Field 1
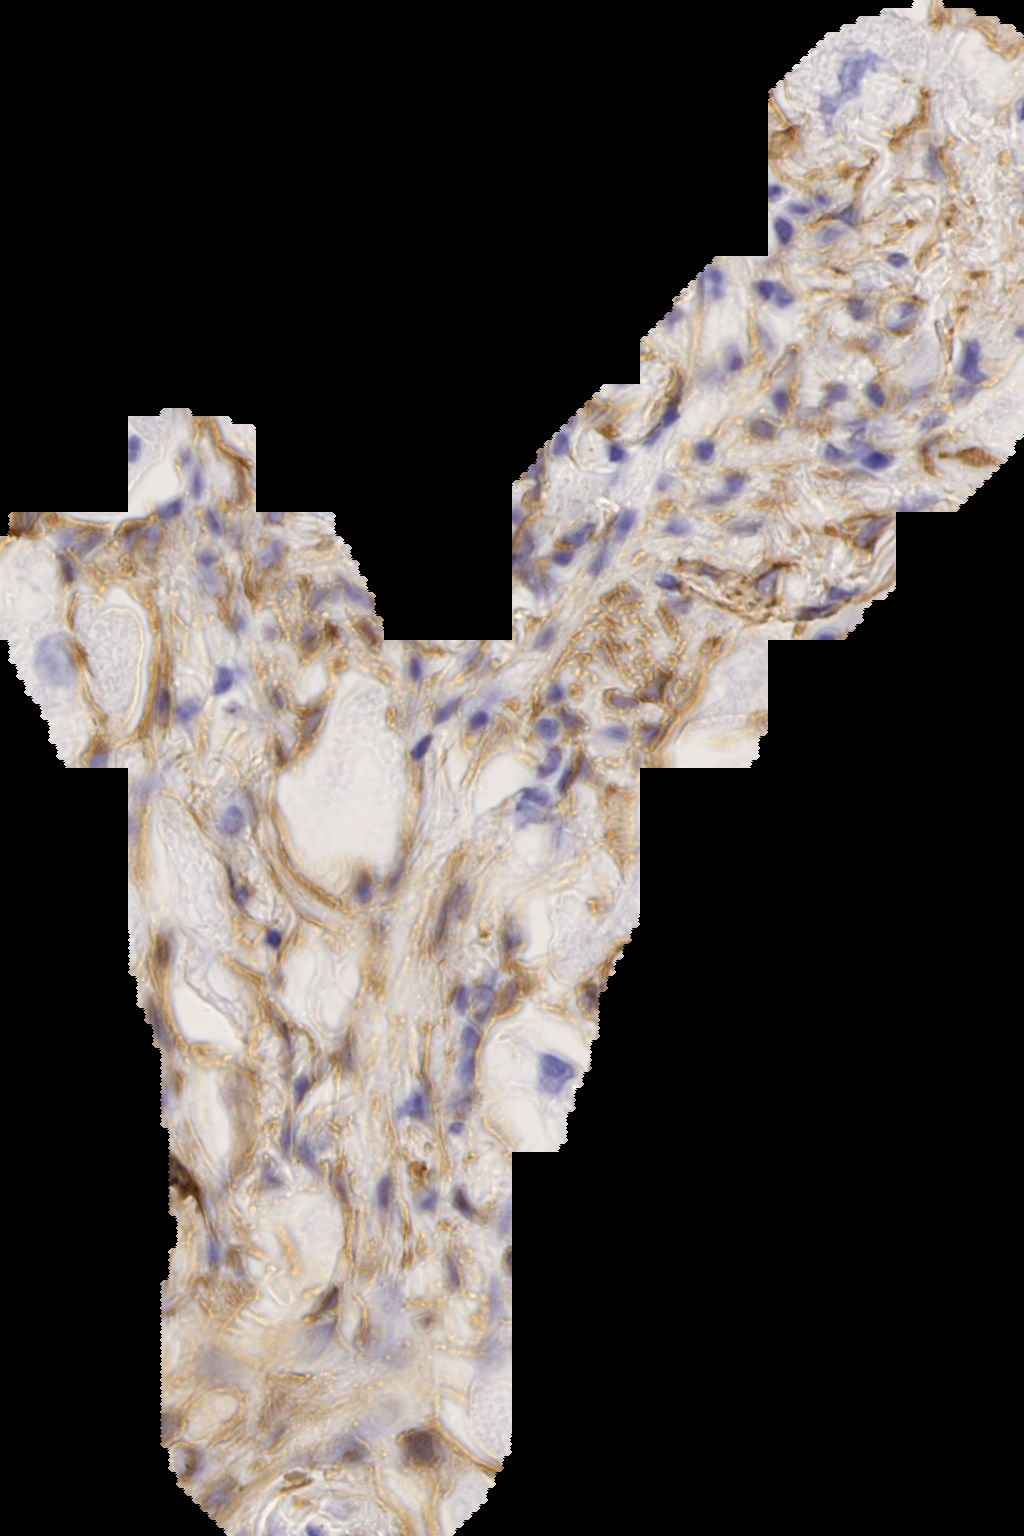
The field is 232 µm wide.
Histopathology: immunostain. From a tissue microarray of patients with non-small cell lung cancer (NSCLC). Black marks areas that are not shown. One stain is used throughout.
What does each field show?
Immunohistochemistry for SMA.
Stroma.
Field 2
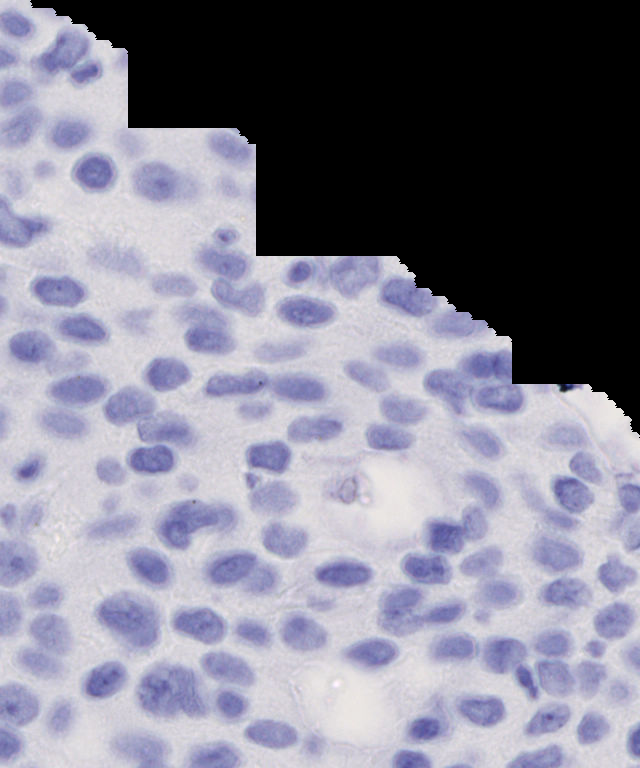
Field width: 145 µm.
Tumor.
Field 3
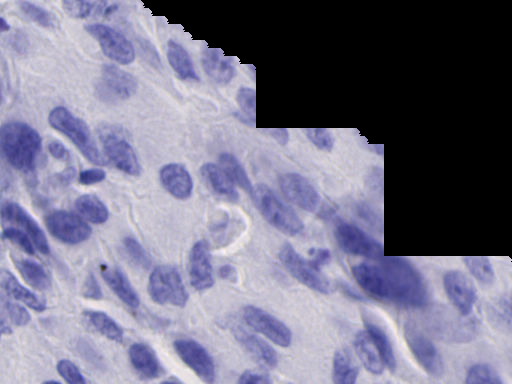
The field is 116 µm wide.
Tumor.